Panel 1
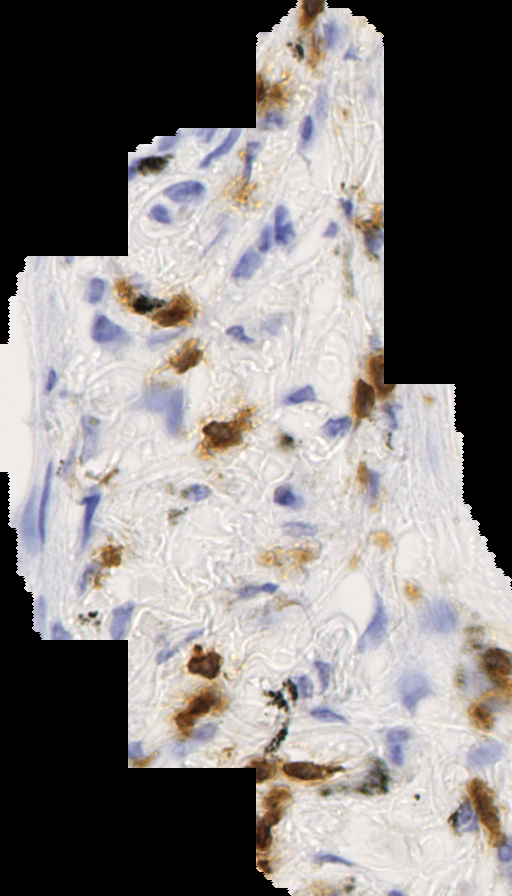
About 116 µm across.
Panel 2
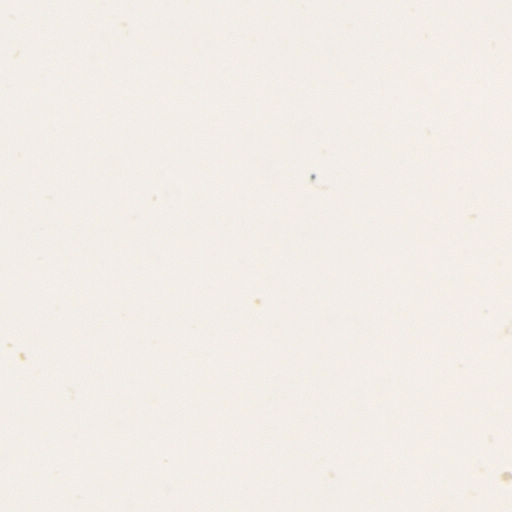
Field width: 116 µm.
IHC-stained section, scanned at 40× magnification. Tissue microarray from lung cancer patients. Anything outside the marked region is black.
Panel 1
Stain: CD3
Tissue: stroma
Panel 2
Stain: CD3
Tissue: background